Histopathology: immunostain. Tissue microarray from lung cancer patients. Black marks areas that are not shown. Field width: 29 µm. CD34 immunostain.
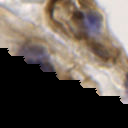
Alveoli.